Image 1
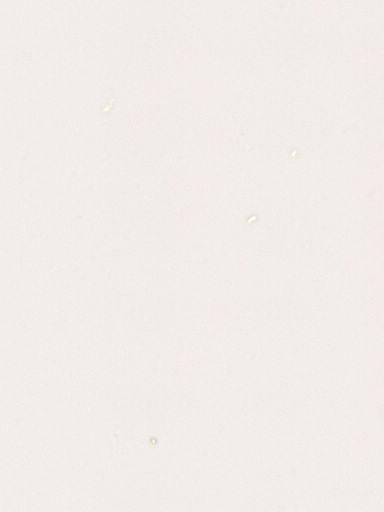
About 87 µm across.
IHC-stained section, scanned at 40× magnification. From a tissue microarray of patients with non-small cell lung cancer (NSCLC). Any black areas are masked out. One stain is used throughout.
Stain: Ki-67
Tissue: background
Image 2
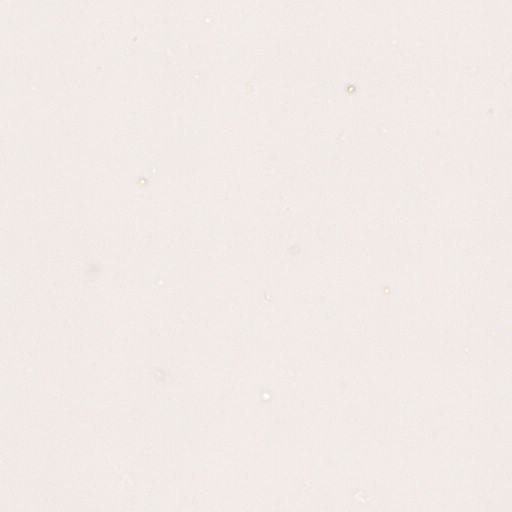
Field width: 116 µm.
Tissue: background
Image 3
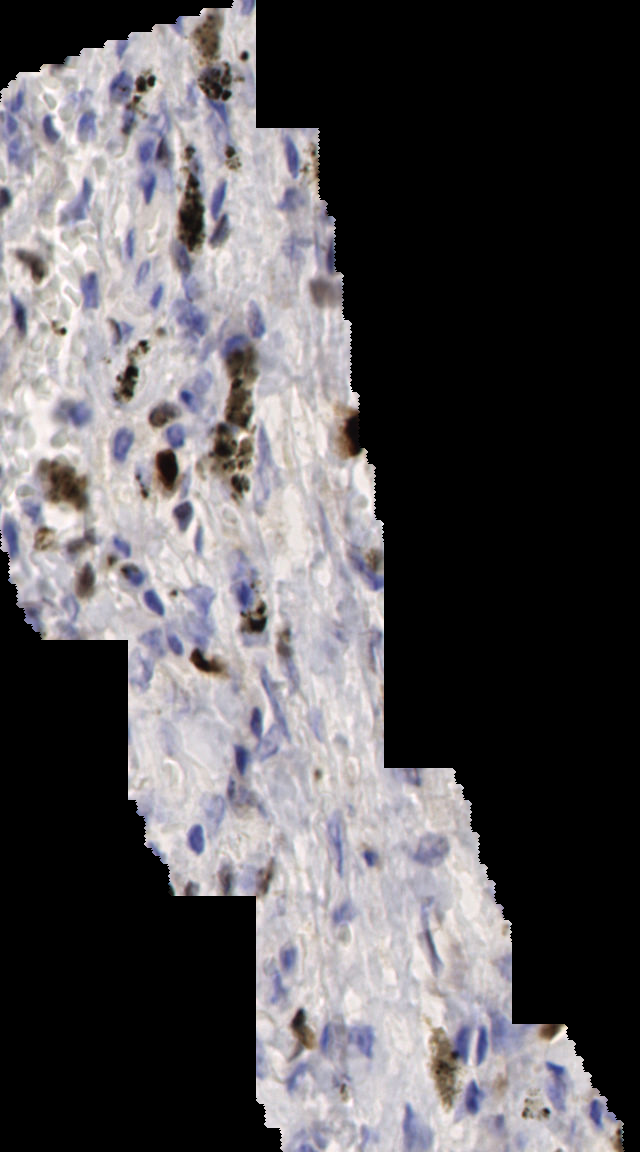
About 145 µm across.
Tissue: stroma
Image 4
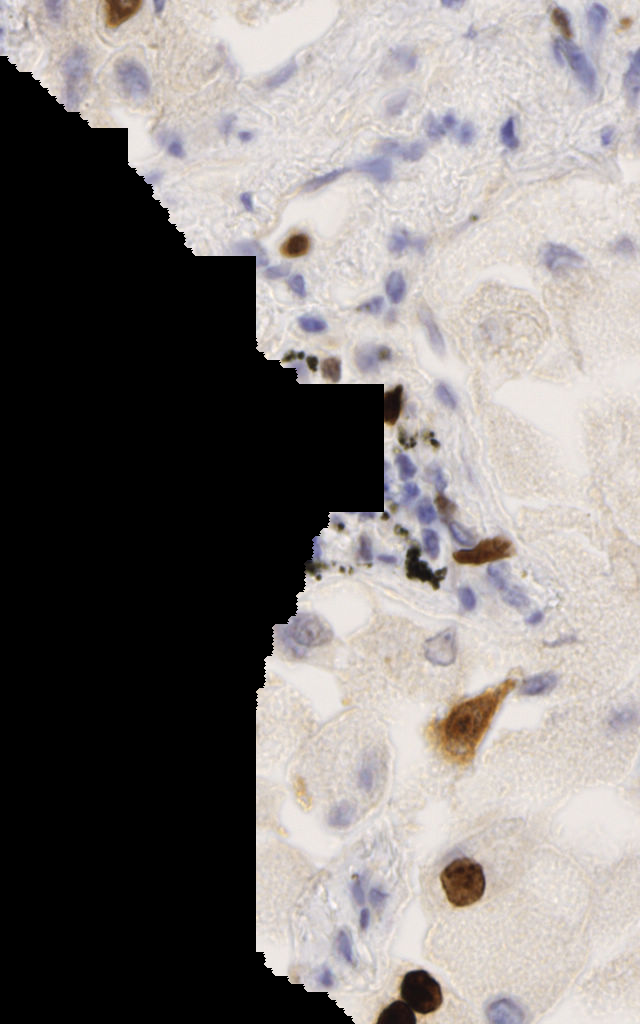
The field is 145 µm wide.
Tissue: tumor